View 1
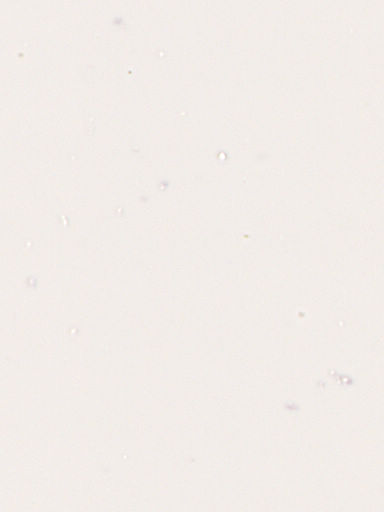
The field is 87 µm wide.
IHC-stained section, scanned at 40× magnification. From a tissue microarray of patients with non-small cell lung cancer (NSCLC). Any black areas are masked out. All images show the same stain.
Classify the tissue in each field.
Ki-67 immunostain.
Background.
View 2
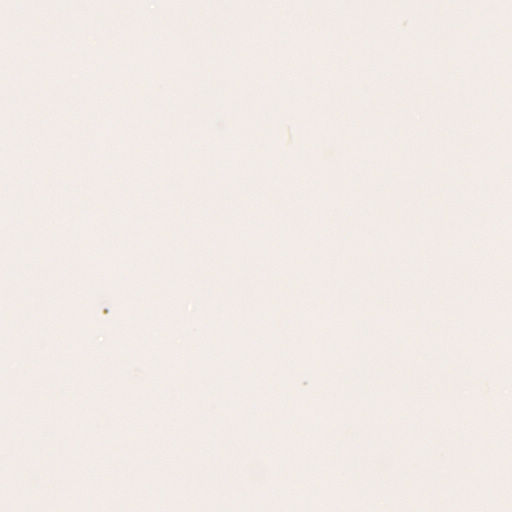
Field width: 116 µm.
Background.
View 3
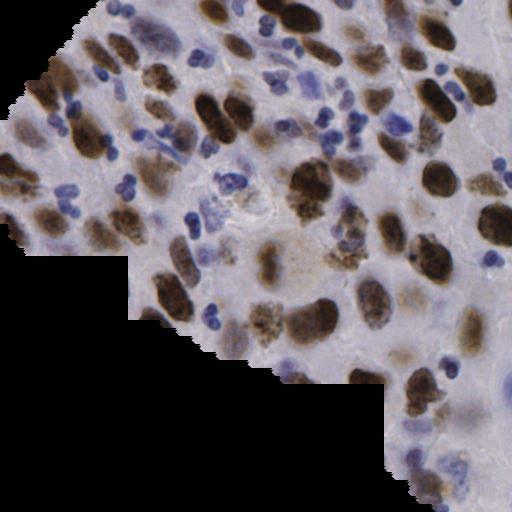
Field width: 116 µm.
Tumor cells.